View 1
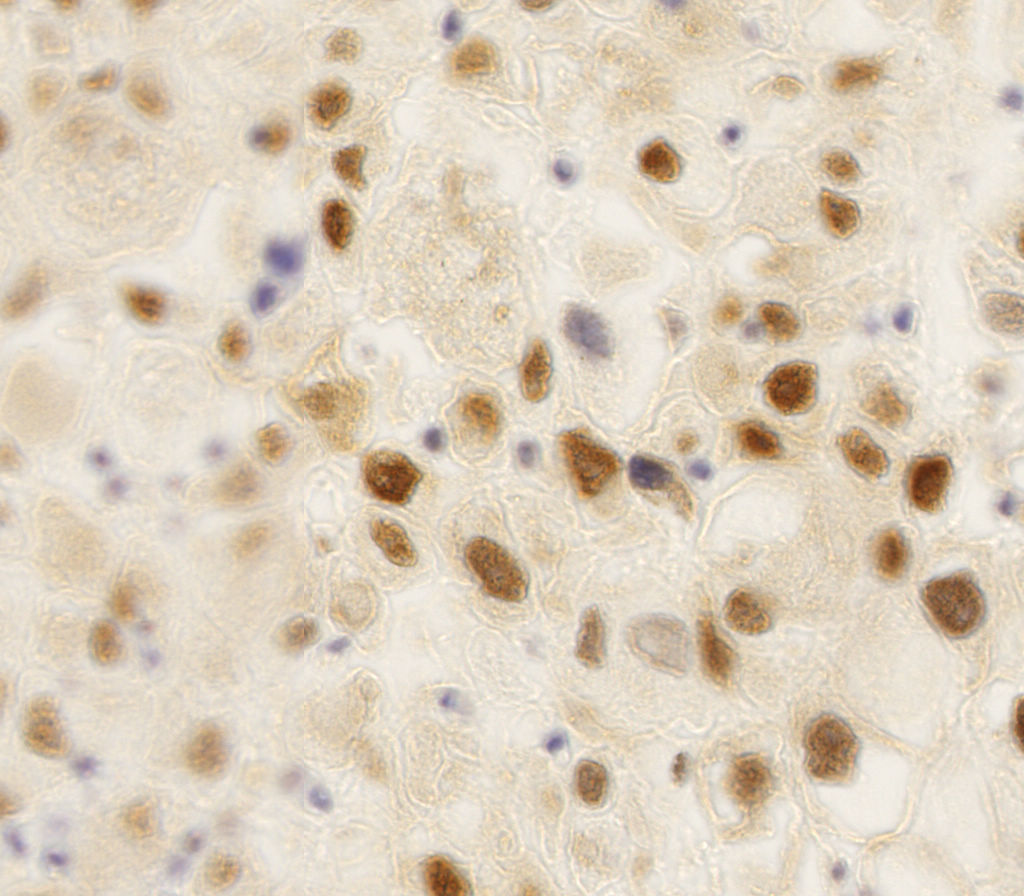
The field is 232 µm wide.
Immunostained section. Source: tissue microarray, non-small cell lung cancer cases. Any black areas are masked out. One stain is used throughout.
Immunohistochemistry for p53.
Tissue type: tumor cells.
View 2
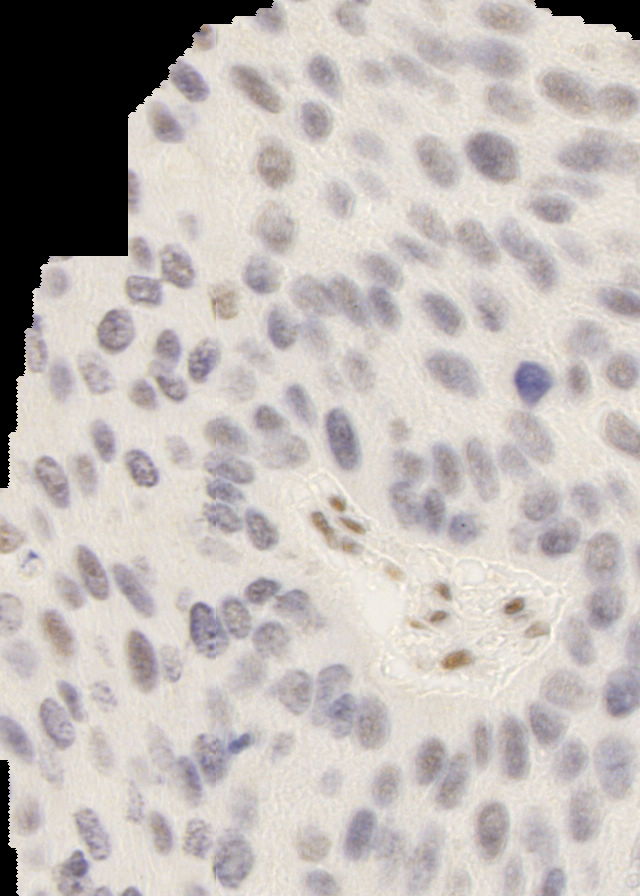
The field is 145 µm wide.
This field shows tumor cells.
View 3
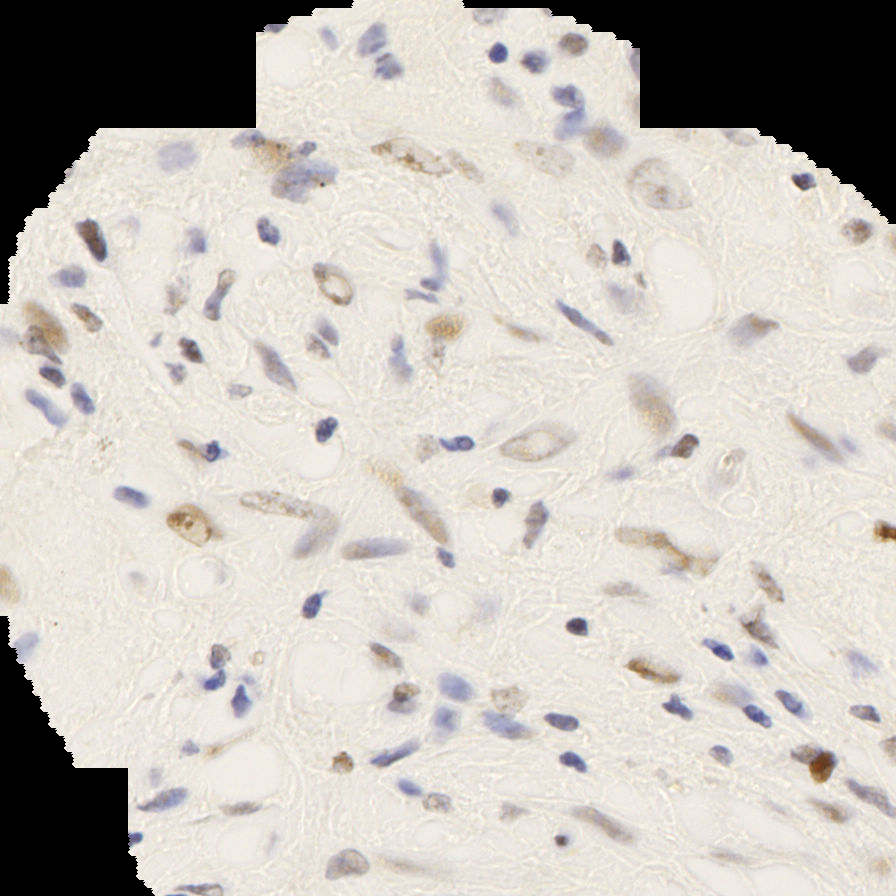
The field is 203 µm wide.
The field consists mainly of stromal tissue.